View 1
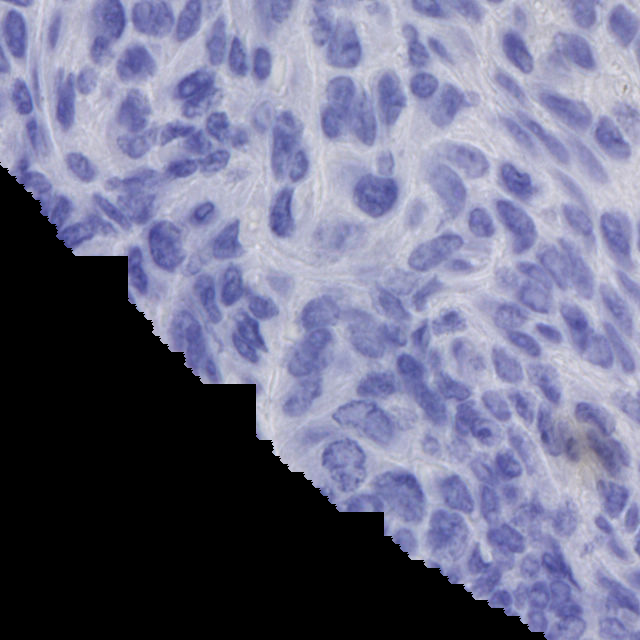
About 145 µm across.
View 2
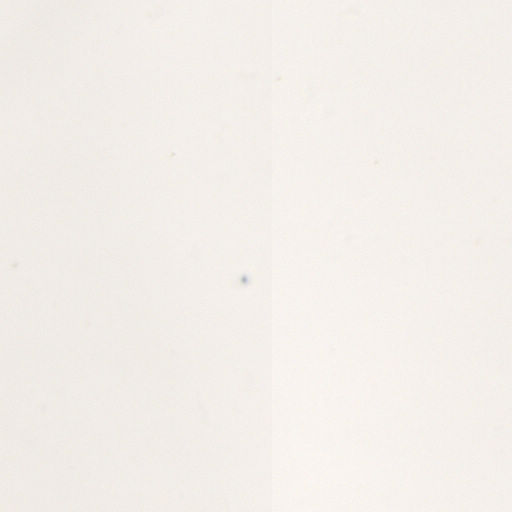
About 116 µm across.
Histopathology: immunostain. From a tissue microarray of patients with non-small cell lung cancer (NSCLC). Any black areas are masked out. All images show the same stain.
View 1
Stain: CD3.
Tumor.
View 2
Tissue type: background.